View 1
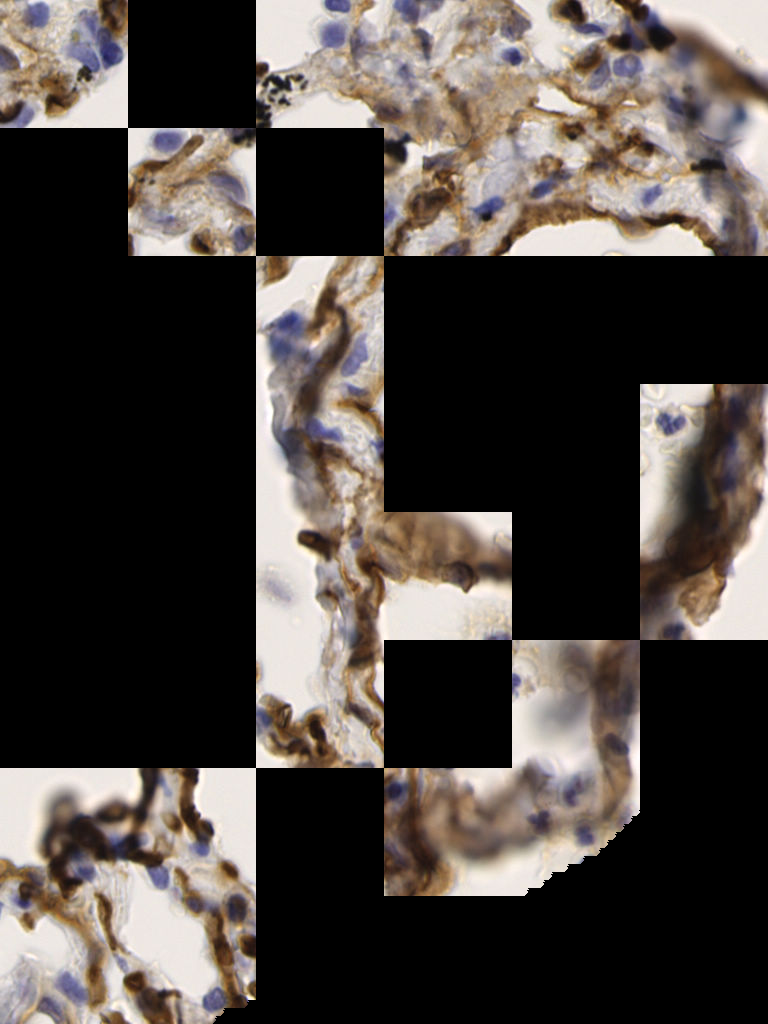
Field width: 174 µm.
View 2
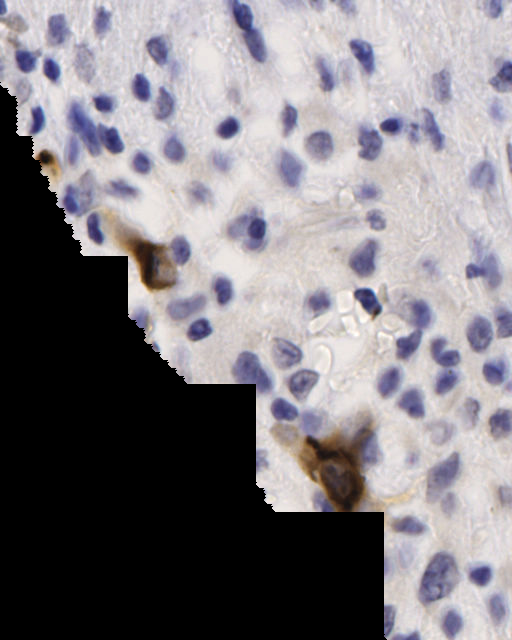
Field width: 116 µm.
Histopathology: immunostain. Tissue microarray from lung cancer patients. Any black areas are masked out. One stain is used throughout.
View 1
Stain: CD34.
{"tissue": "alveoli"}
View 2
{"tissue": "stroma"}